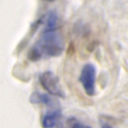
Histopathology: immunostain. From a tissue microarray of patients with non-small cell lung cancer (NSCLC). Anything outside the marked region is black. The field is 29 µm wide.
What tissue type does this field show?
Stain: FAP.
Alveolar tissue.